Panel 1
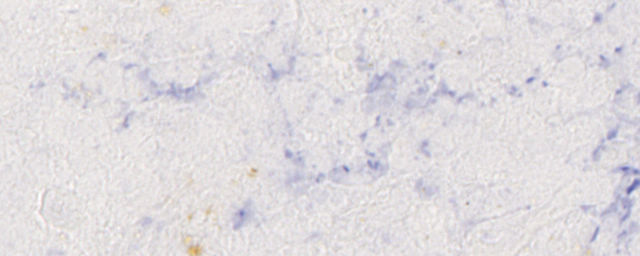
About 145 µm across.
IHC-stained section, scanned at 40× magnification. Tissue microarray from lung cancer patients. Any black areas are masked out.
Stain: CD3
Tissue: necrosis
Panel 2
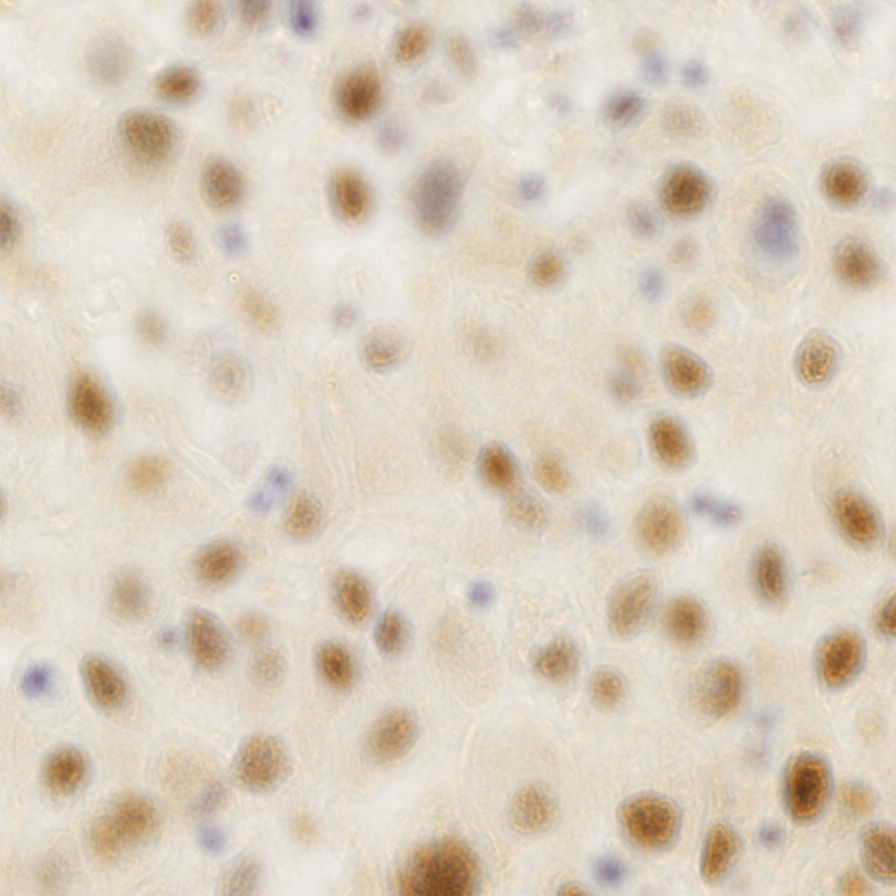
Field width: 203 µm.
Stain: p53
Tissue: tumor